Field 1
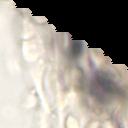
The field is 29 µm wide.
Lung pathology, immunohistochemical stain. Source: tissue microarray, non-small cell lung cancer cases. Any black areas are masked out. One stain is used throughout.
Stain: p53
Tissue: alveoli
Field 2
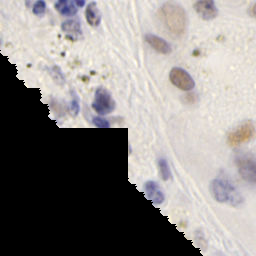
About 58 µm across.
Tissue: tumor
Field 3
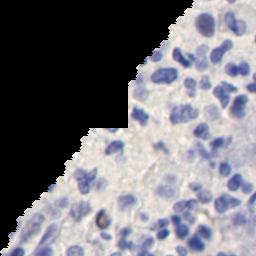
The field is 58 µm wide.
Tissue: stroma
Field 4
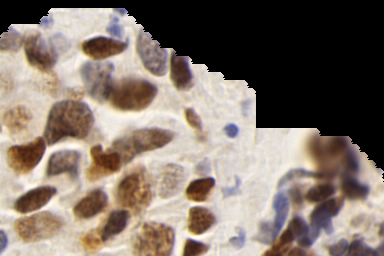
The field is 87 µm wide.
Tissue: tumor
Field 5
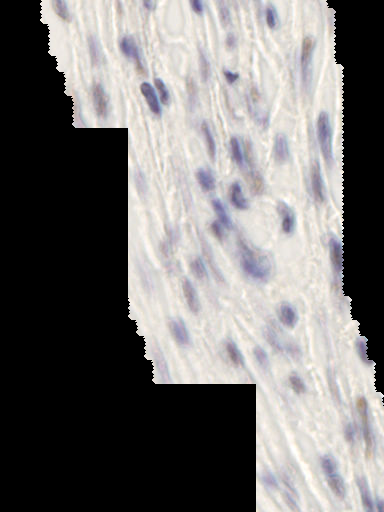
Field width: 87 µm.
Tissue: stroma